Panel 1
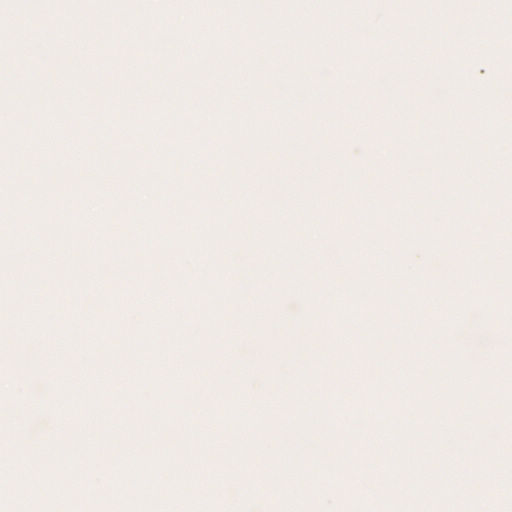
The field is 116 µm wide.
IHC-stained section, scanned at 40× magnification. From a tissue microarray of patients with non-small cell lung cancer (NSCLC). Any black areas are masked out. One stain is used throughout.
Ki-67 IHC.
Tissue type: background.
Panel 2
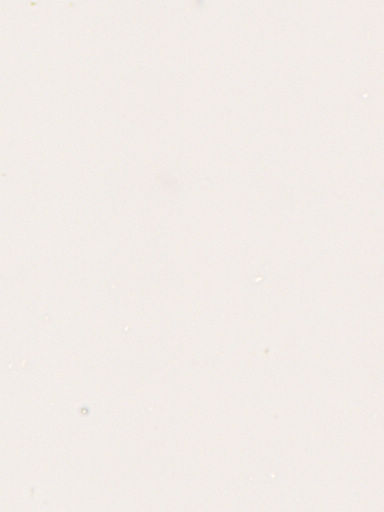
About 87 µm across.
Background.
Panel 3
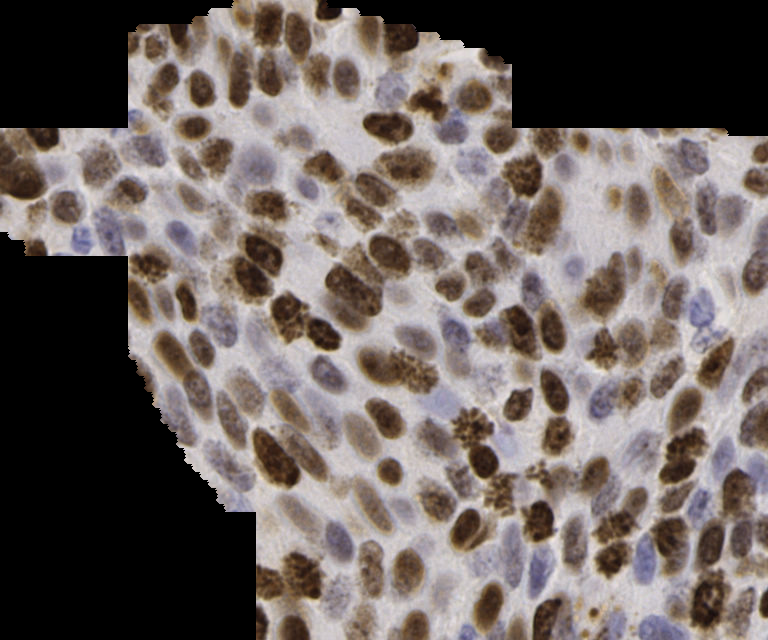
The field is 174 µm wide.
This field shows tumor tissue.